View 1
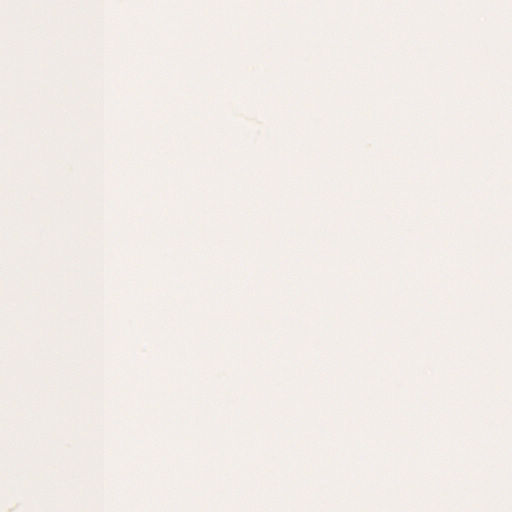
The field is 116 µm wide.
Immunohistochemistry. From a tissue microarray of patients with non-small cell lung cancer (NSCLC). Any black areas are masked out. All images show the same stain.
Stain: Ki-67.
{"tissue": "background"}
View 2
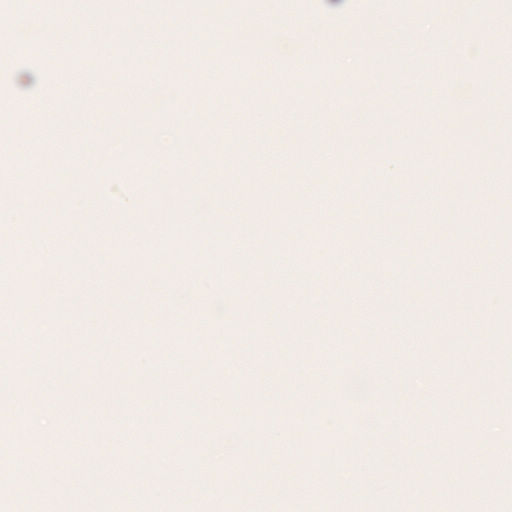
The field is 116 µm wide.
{"tissue": "background"}